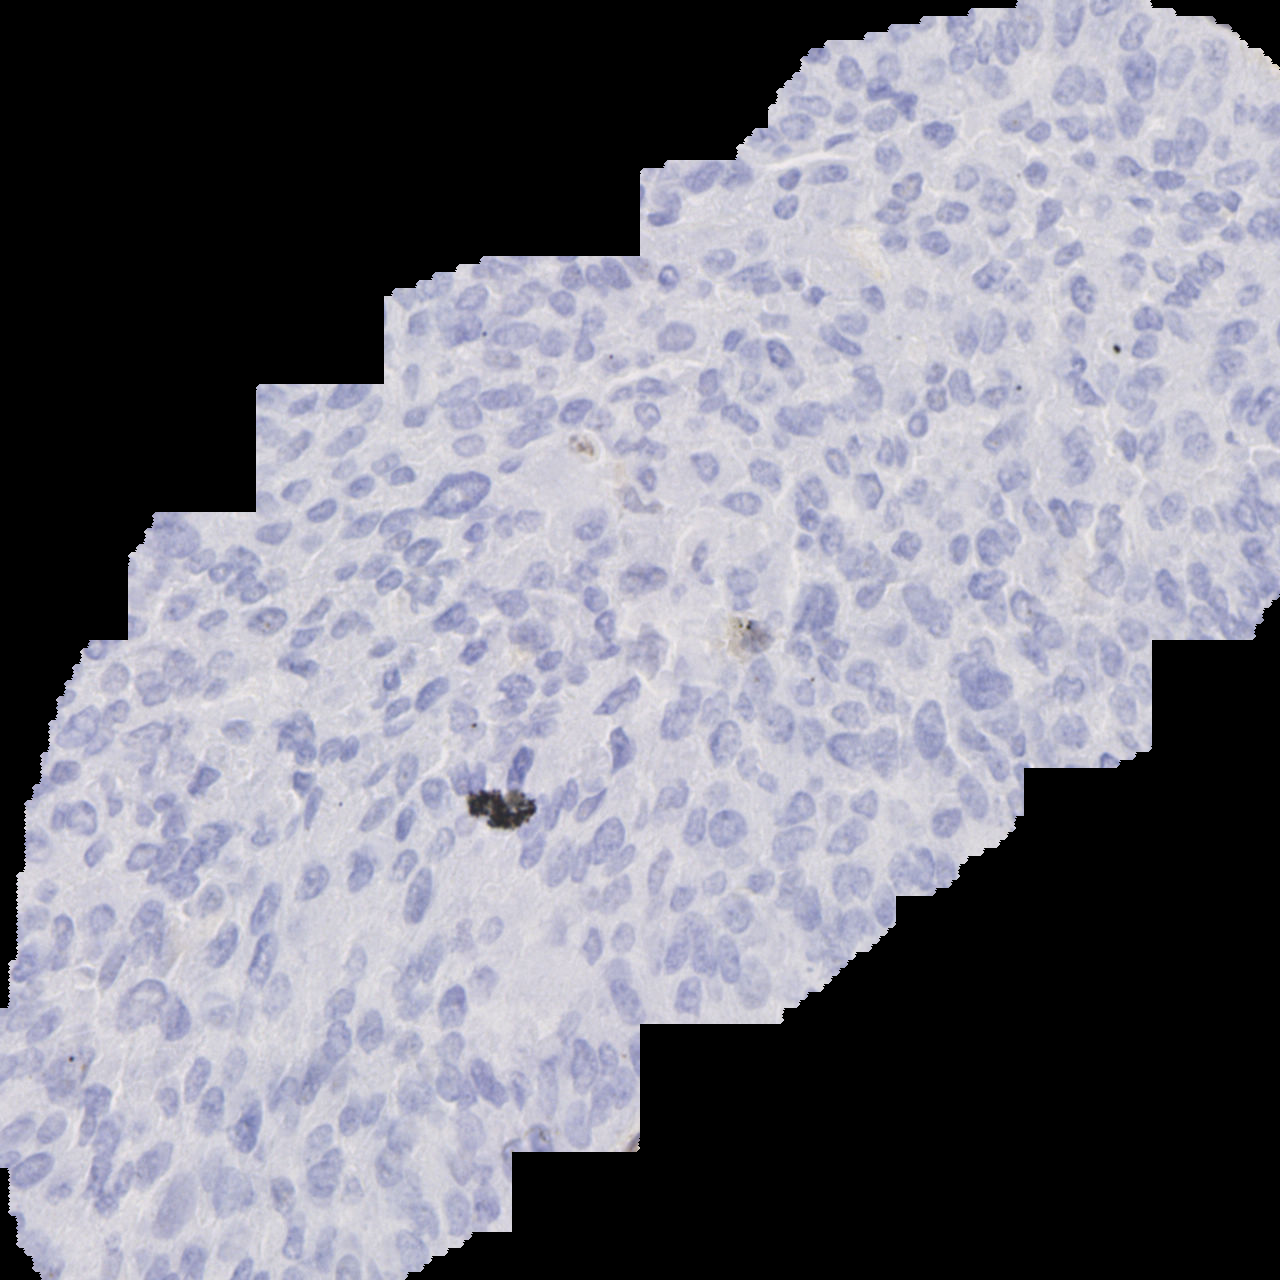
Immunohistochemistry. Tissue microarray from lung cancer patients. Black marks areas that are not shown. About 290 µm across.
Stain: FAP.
Tumor.